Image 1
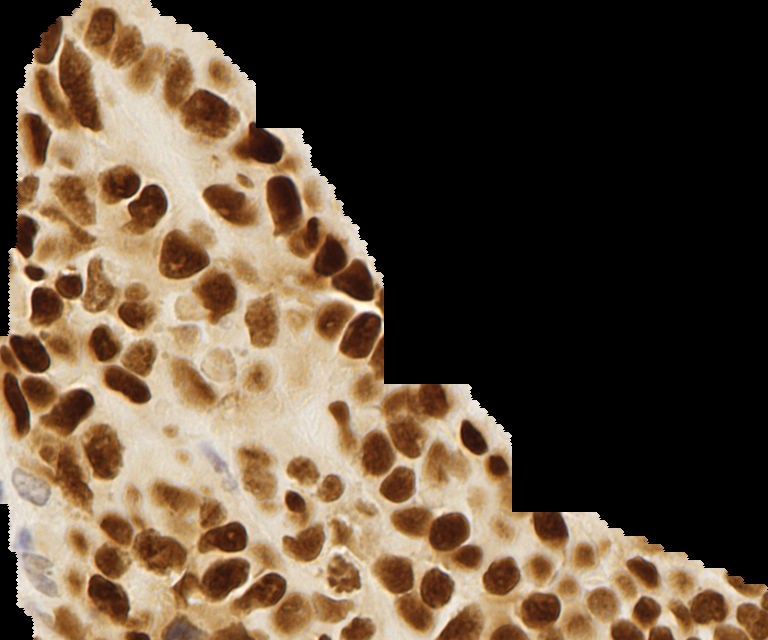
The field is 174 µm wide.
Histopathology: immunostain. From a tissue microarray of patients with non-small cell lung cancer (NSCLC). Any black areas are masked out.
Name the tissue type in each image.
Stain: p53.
Tumor cells.
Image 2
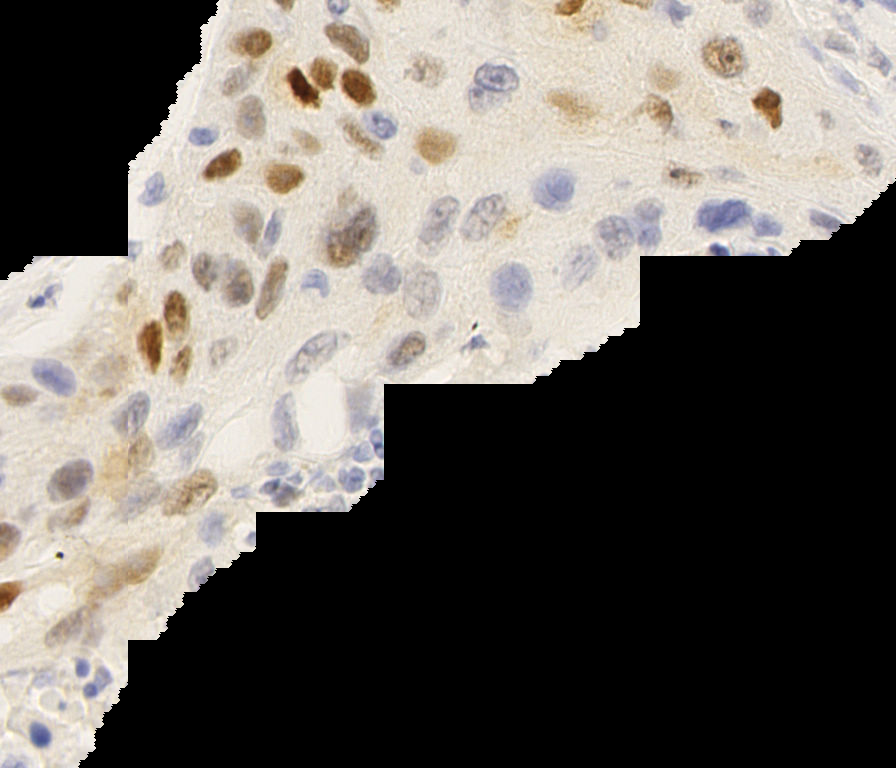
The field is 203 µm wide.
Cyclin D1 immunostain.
Tumor cells.
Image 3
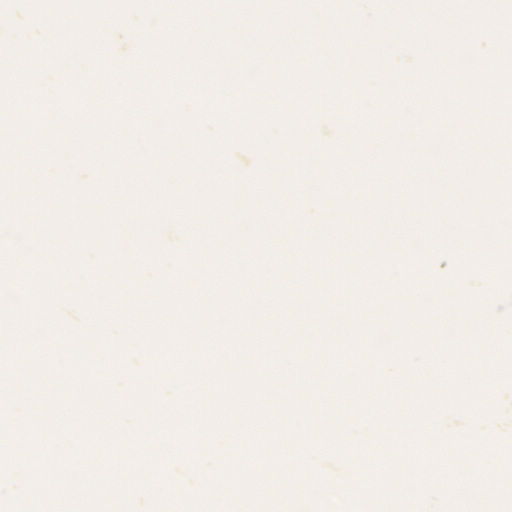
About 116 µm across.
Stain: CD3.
Background.
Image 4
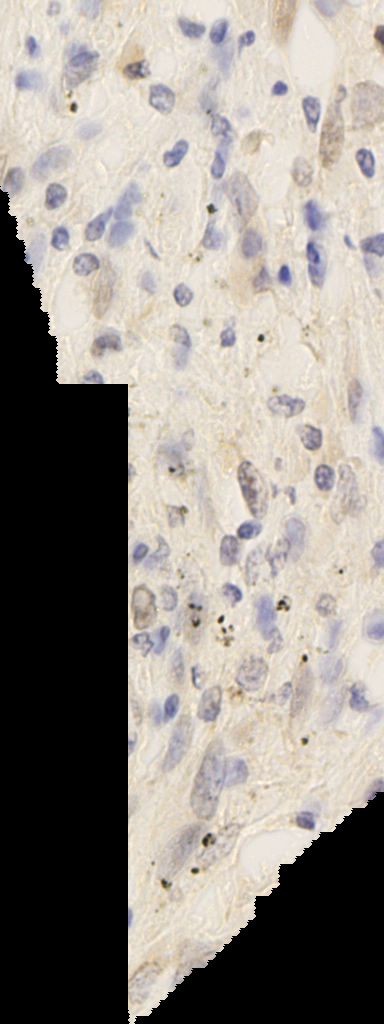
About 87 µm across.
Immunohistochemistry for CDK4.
Stromal tissue.
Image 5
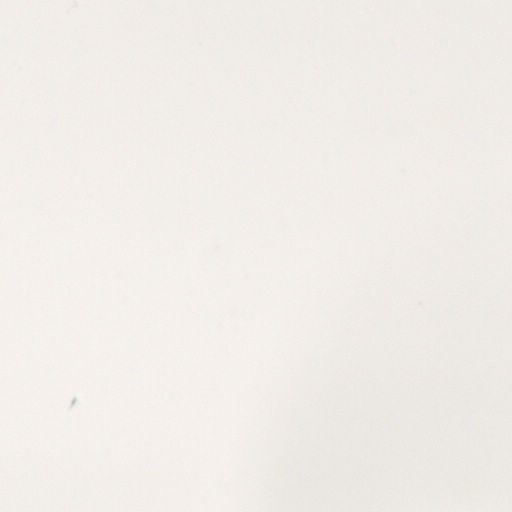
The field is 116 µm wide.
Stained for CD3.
Background.
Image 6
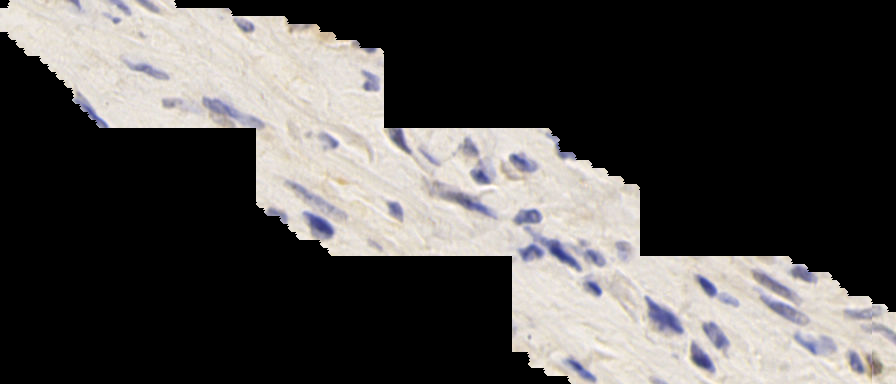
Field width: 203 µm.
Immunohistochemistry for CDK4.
Stromal tissue.